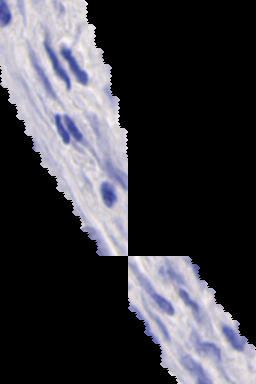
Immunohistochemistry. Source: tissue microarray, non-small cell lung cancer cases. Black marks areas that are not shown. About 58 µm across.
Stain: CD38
Tissue: stroma